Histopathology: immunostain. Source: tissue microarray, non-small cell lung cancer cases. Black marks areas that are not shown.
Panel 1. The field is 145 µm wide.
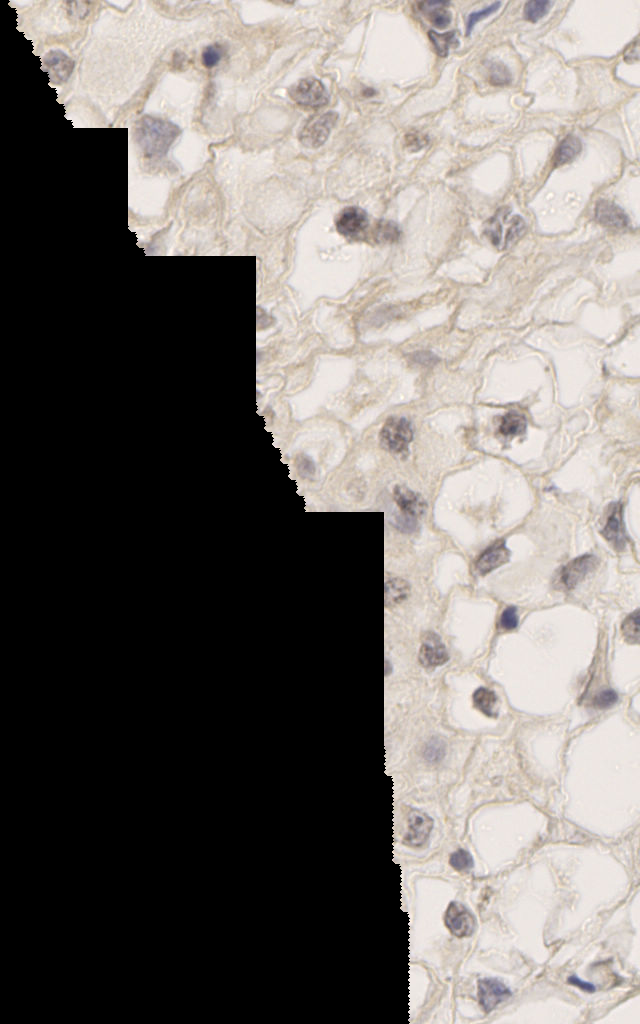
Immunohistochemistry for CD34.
Tissue type: tumor.
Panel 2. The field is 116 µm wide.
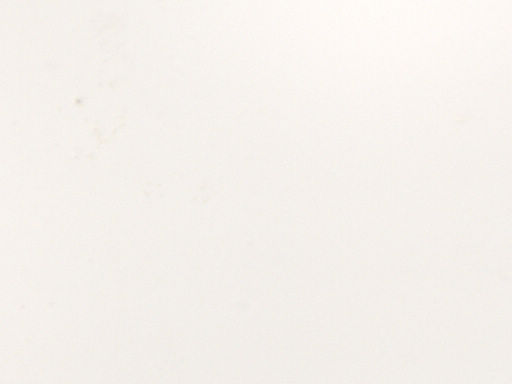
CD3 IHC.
Background.
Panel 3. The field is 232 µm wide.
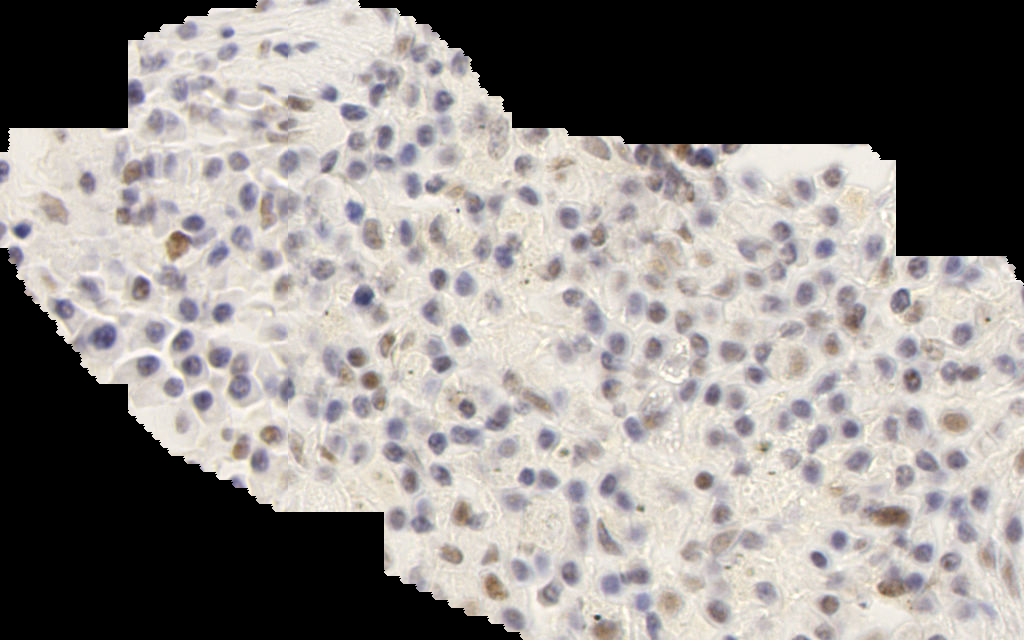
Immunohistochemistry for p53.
Immune cells.